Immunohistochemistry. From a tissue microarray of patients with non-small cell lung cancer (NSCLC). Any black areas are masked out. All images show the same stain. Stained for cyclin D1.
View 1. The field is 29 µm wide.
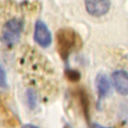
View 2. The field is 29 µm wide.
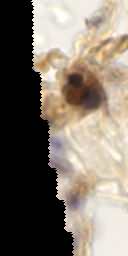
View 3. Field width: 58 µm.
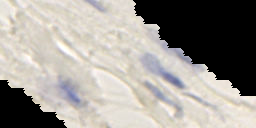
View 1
Alveolar tissue.
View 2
The region was marked as alveolar tissue.
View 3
The field consists mainly of stroma.